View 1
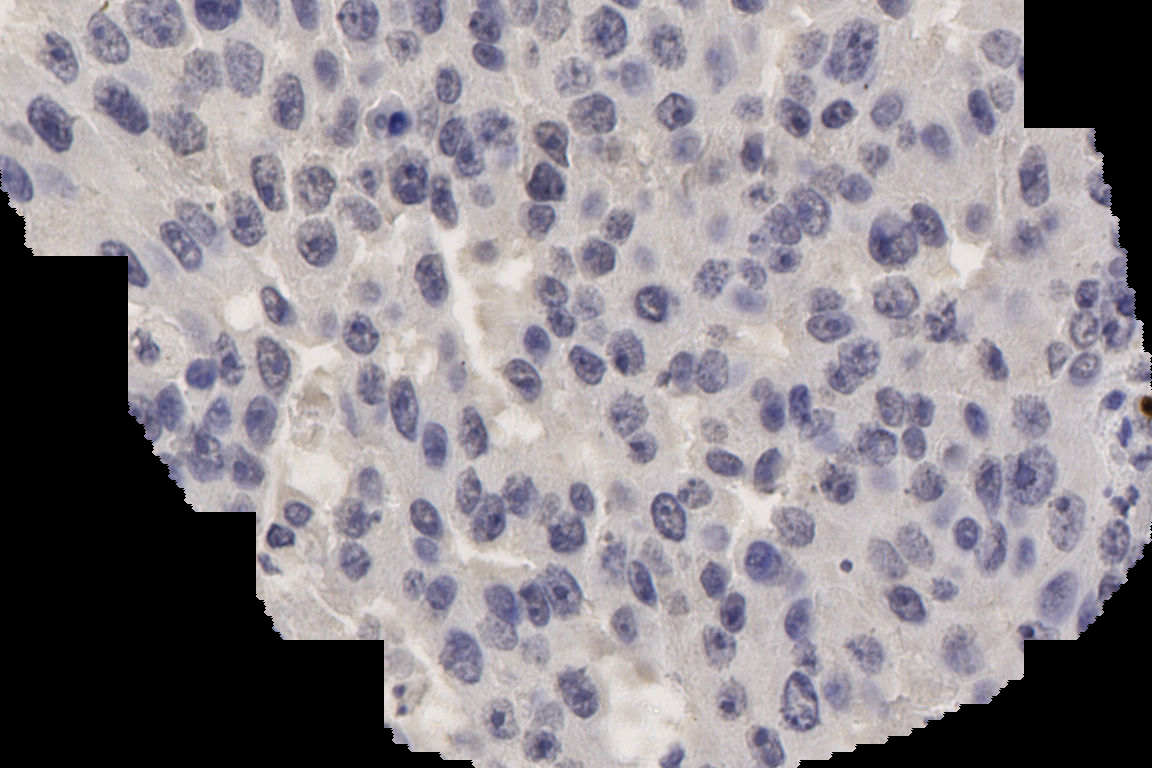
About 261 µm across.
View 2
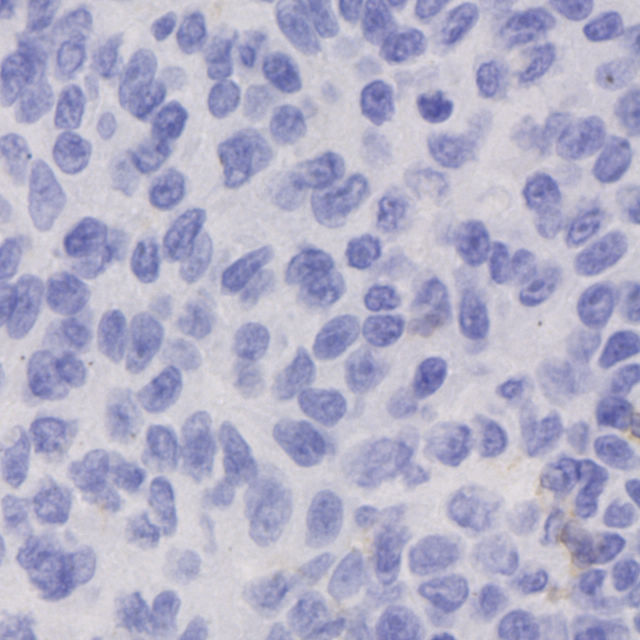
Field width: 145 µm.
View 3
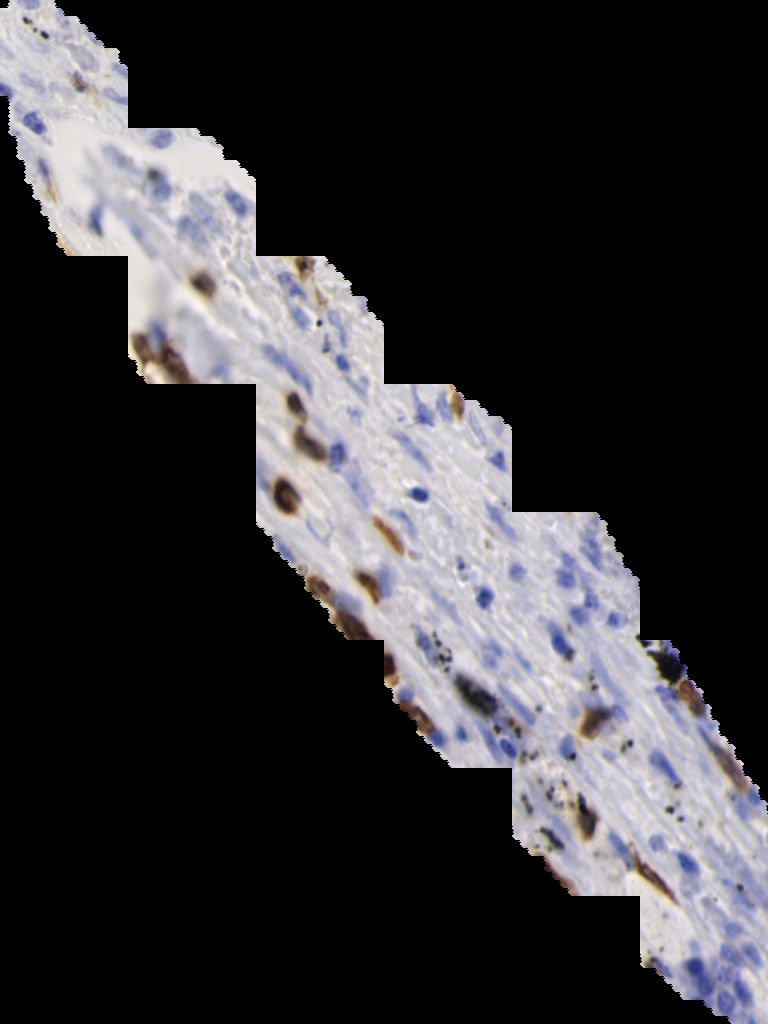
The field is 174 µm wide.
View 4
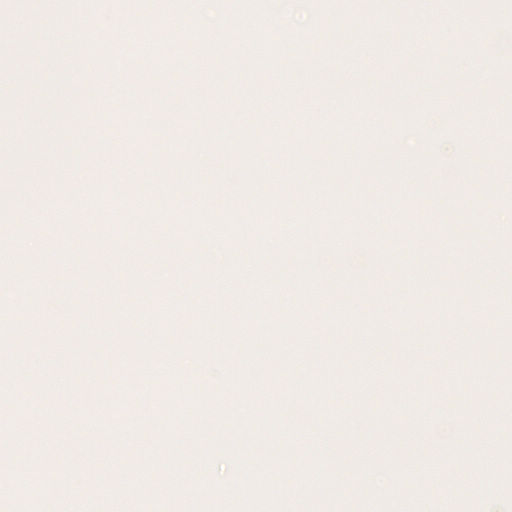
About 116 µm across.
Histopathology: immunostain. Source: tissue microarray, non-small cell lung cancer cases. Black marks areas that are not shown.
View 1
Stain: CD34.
This field shows tumor tissue.
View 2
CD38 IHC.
Tissue type: tumor tissue.
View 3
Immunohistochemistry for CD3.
The field consists mainly of stroma.
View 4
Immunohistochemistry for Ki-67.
Tissue type: background.